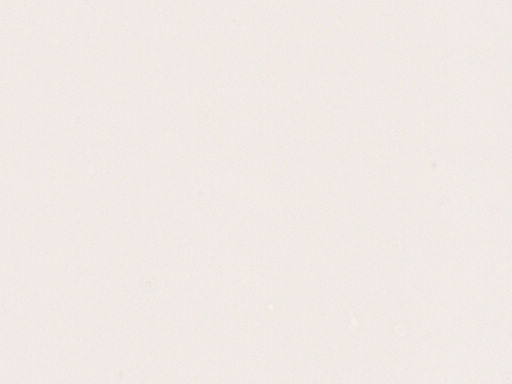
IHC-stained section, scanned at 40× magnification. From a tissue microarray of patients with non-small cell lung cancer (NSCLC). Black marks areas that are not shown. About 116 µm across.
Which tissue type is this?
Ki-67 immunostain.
Background.